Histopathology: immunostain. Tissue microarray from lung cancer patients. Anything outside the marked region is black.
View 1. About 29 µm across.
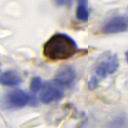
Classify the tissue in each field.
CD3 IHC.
Alveoli.
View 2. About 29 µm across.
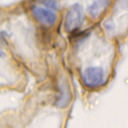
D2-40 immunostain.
Alveoli.